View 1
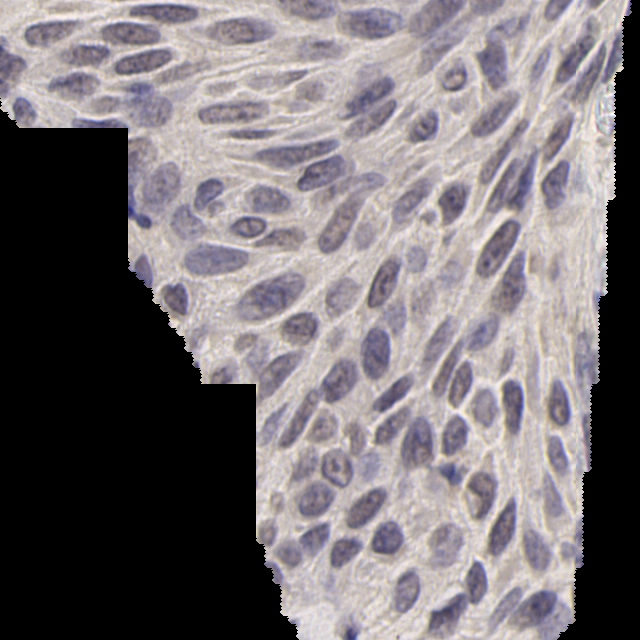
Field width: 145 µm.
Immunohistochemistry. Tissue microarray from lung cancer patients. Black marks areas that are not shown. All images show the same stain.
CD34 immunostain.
{"tissue": "tumor"}
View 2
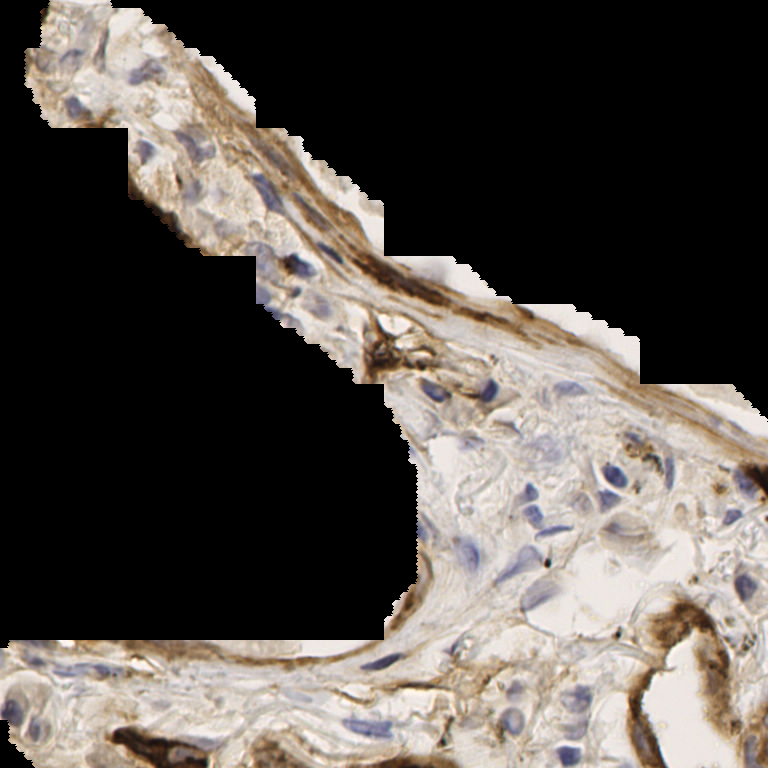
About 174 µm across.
{"tissue": "stroma"}